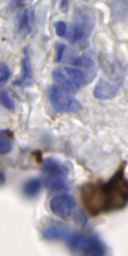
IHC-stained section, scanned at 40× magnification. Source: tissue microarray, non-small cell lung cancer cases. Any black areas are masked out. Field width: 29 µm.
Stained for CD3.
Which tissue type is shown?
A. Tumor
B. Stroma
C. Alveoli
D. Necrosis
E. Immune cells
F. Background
C. Alveoli